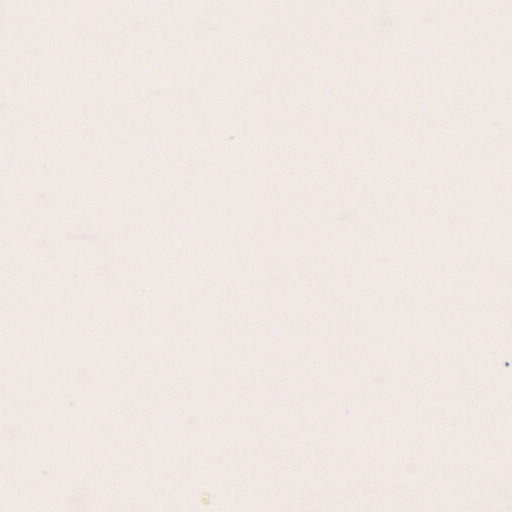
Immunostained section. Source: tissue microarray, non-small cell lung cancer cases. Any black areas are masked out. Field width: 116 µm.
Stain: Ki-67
Tissue: background